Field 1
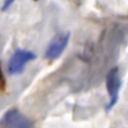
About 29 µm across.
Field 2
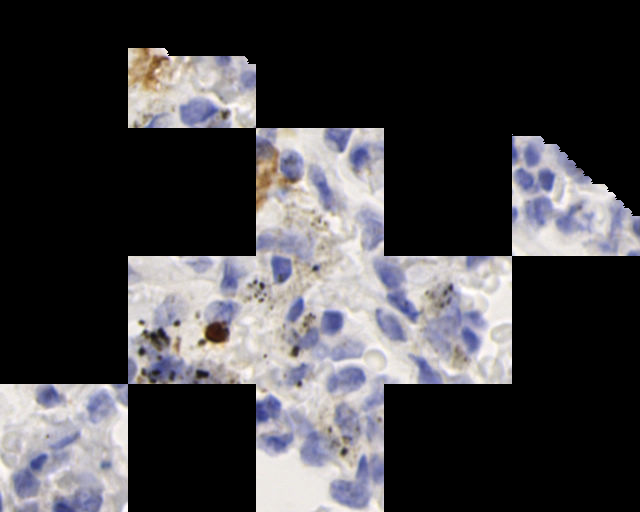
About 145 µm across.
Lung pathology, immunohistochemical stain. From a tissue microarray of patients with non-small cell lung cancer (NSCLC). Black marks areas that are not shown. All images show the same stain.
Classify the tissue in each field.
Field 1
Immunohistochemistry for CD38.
Alveoli.
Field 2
Alveoli.